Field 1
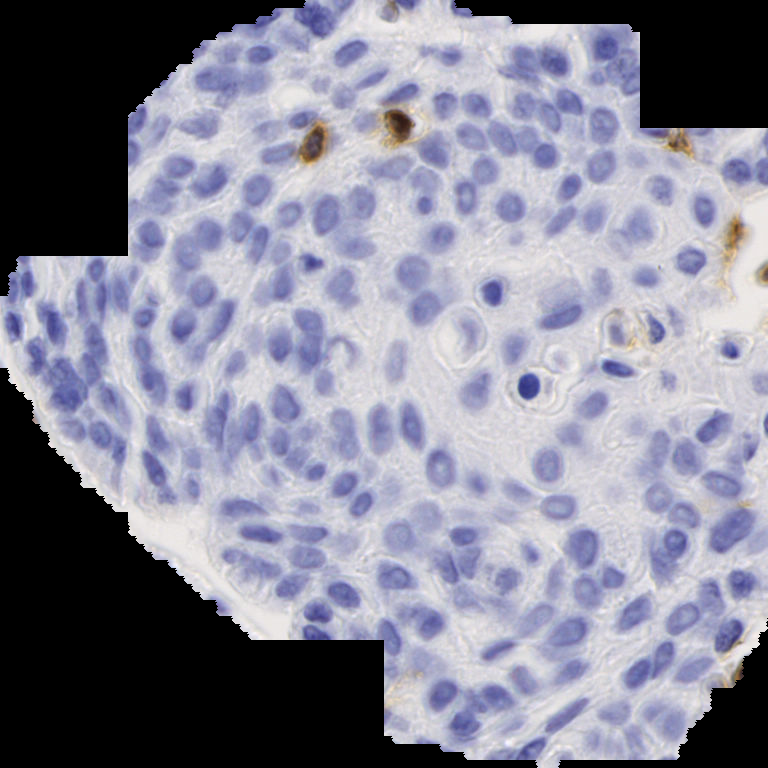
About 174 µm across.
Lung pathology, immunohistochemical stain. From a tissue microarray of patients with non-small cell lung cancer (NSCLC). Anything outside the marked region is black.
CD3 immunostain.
{"tissue": "tumor"}
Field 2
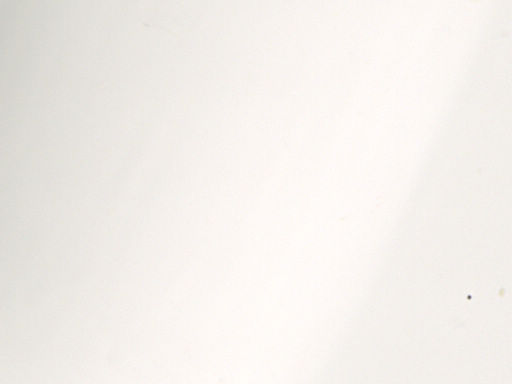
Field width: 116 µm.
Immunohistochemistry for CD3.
{"tissue": "background"}
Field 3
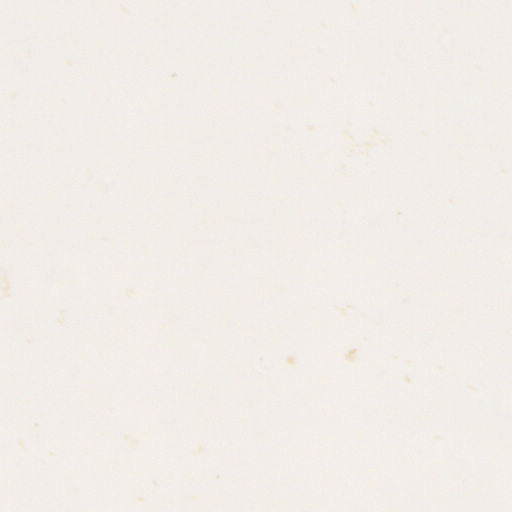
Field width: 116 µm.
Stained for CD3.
{"tissue": "background"}
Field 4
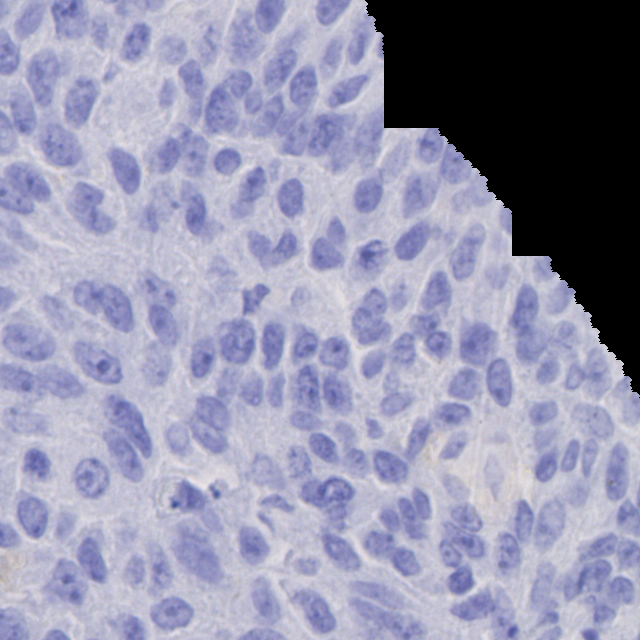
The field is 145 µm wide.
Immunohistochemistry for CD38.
{"tissue": "tumor"}